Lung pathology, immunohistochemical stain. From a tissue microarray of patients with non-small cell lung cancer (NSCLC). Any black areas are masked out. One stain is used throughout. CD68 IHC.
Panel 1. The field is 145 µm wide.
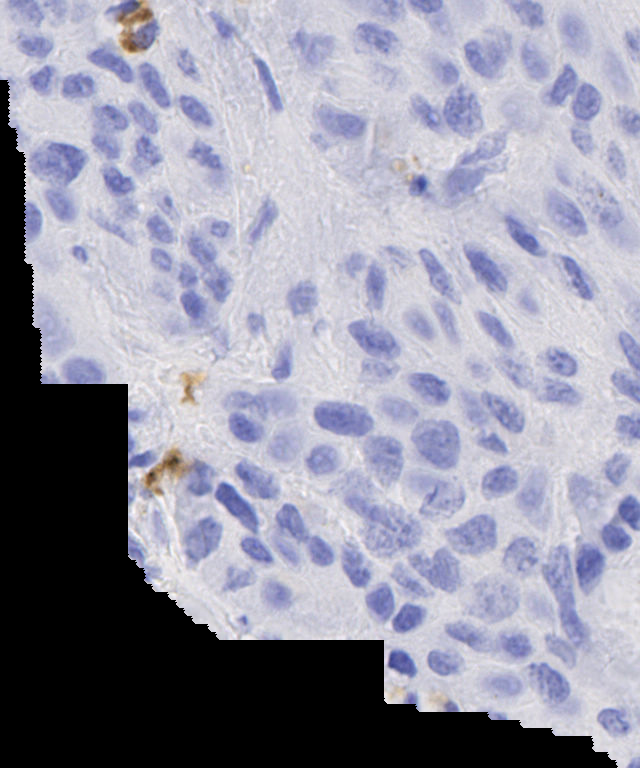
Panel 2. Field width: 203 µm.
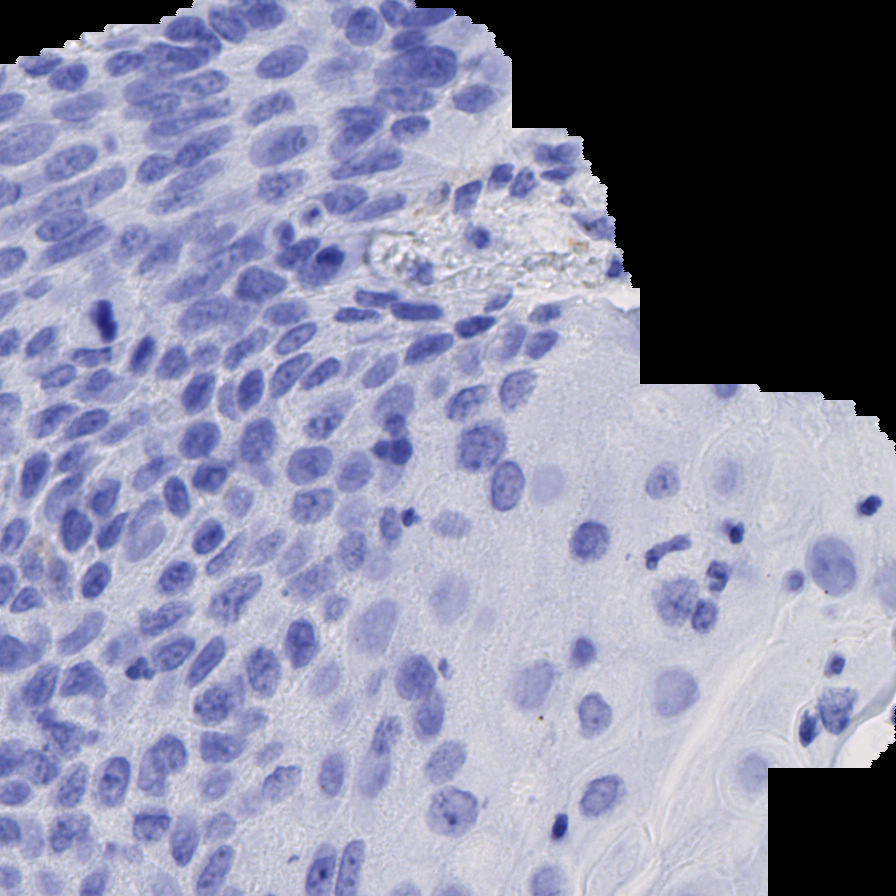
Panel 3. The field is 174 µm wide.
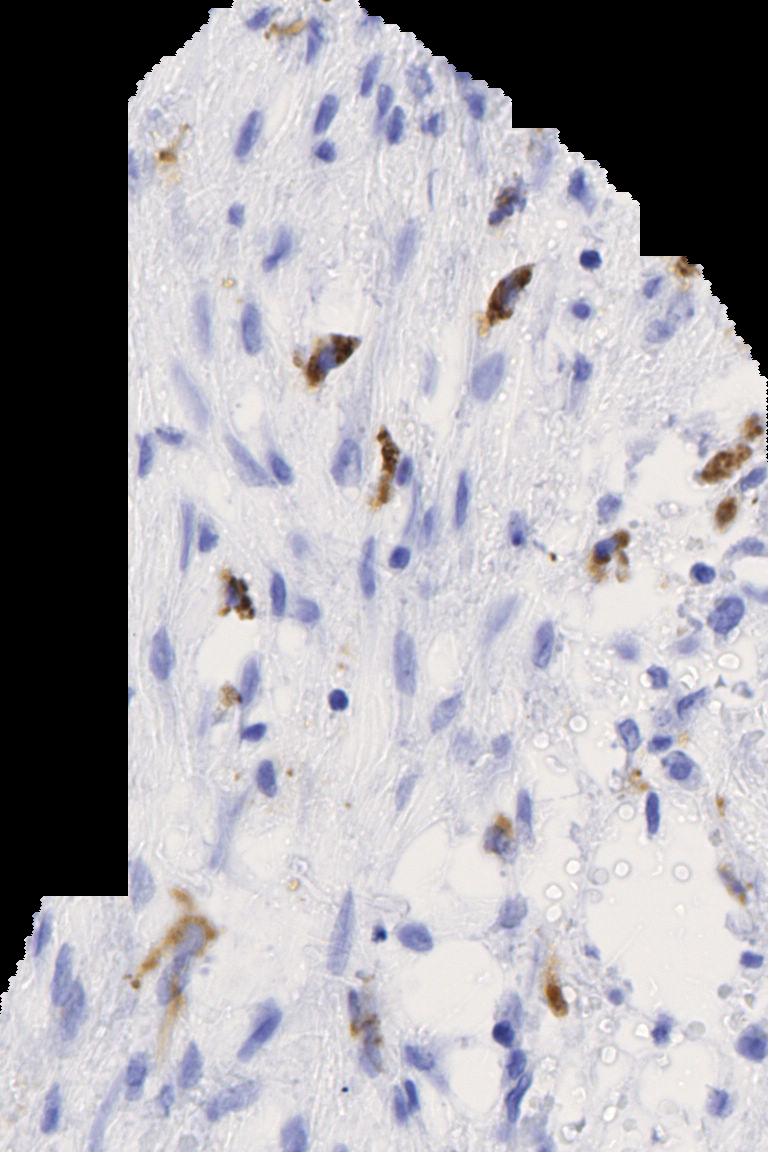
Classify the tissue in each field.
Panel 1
Tumor tissue.
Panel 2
Tumor tissue.
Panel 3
Stromal tissue.